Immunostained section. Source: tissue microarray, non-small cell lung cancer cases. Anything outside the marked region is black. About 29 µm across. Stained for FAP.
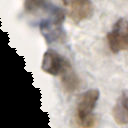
Predominantly alveolar tissue.